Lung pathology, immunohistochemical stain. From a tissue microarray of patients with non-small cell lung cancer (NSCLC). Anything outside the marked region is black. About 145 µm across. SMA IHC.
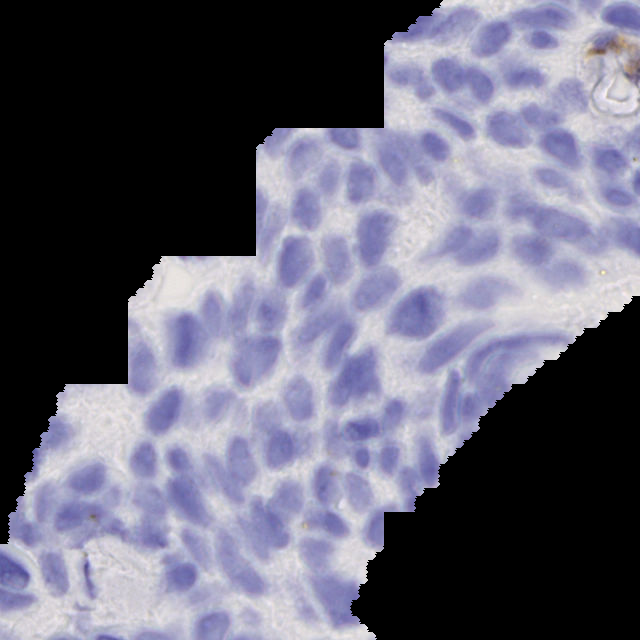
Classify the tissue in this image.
Tumor tissue.